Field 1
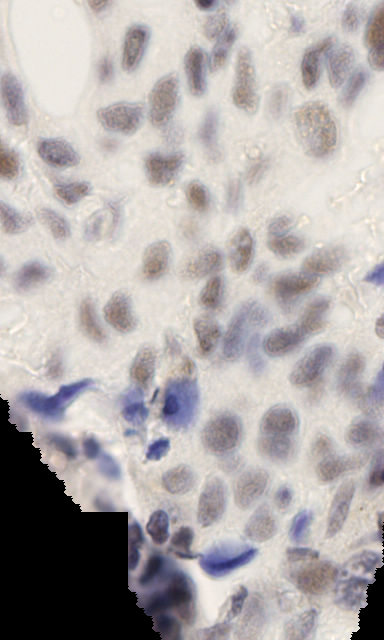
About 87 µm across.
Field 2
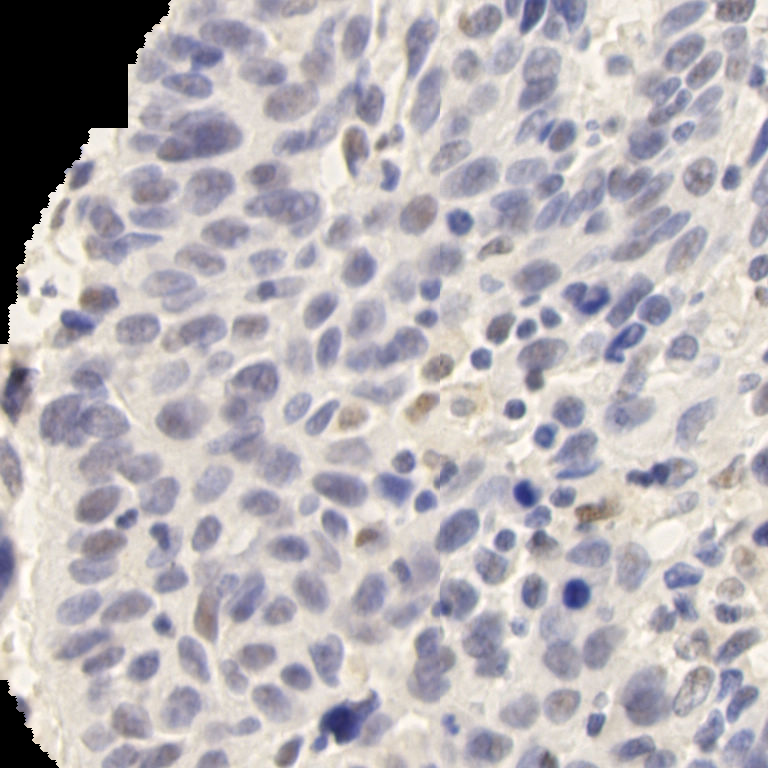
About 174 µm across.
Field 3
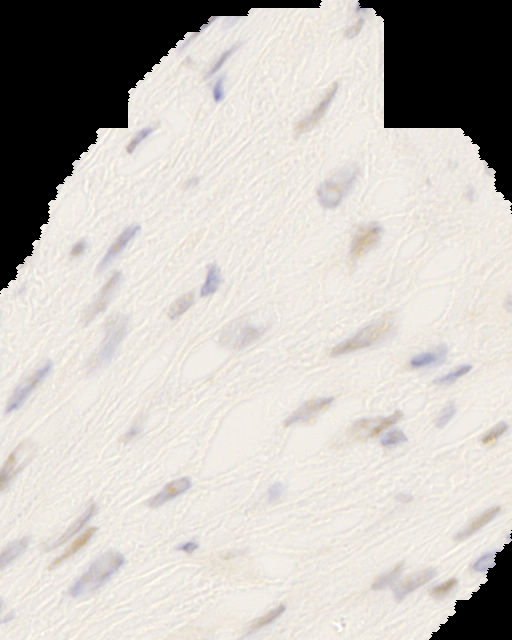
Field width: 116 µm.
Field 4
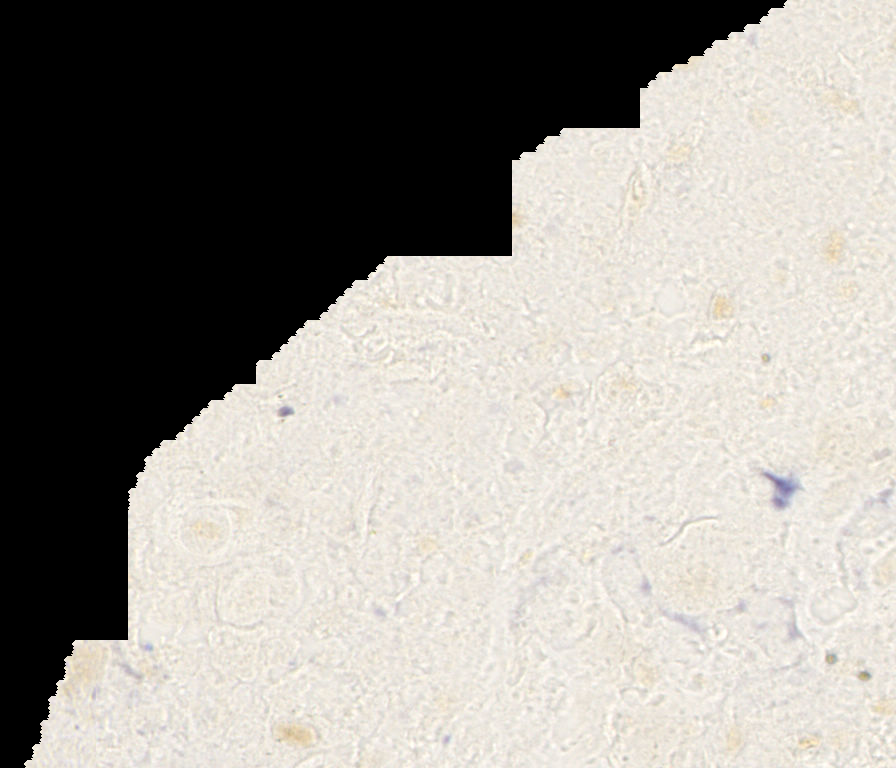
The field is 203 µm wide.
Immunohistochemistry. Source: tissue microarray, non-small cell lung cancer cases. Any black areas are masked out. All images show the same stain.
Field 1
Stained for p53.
{"tissue": "tumor"}
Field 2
{"tissue": "tumor"}
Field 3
{"tissue": "stroma"}
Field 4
{"tissue": "necrosis"}